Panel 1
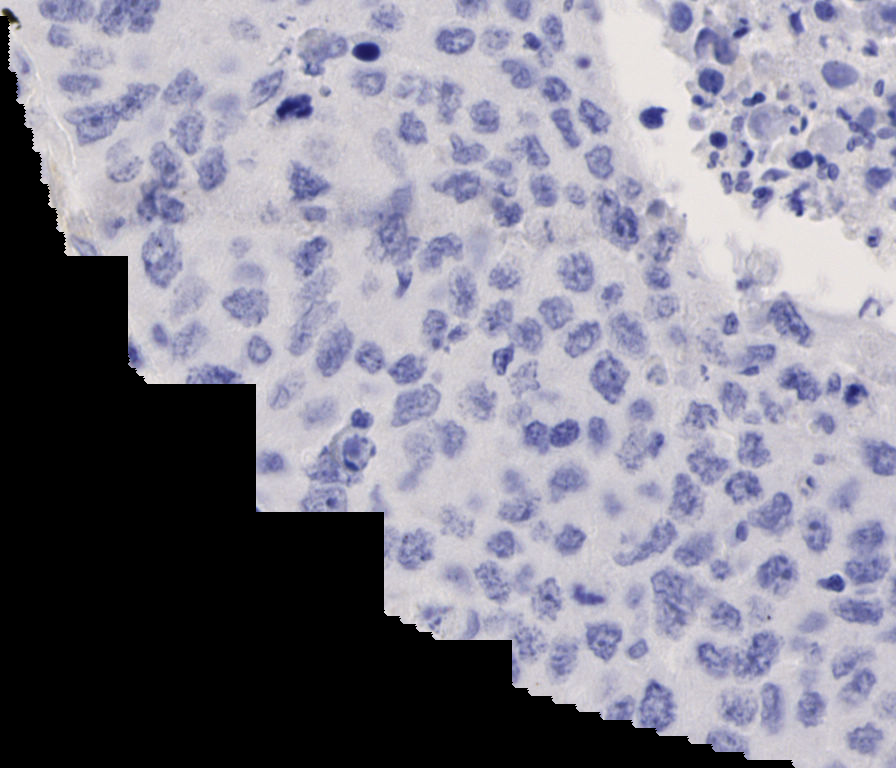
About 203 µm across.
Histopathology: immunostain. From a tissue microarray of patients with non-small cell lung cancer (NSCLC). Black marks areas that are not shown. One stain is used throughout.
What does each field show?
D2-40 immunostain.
Tumor.
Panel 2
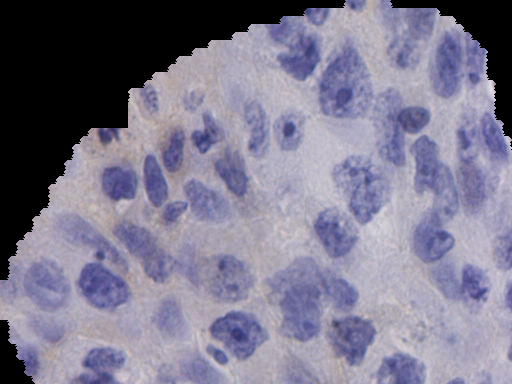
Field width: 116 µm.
Tumor.
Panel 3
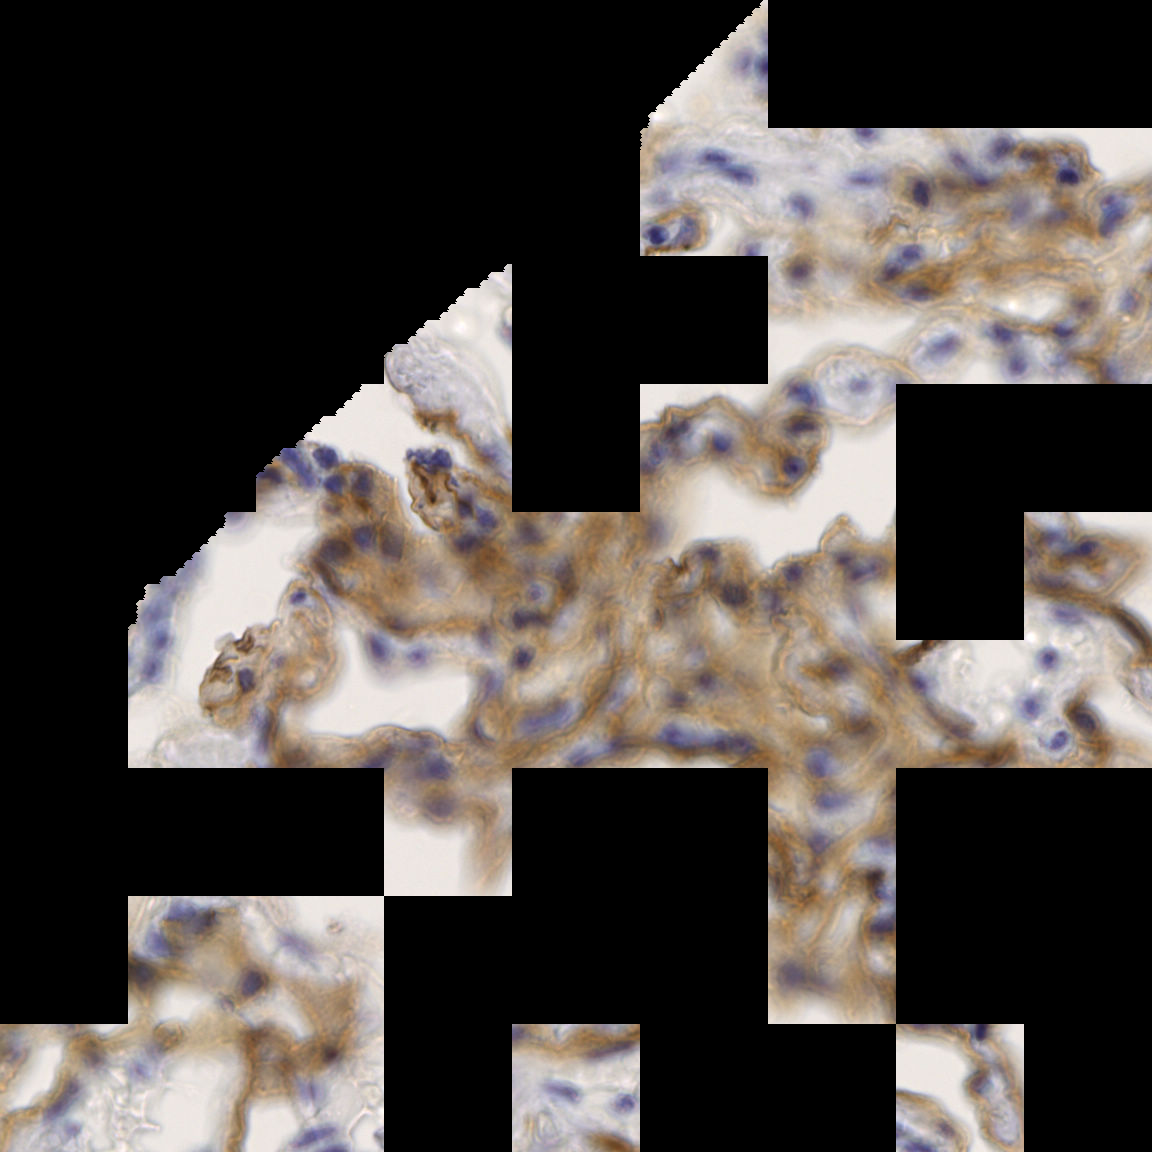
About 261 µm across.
Alveoli.
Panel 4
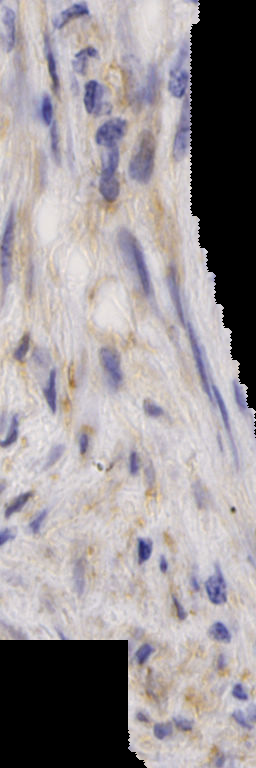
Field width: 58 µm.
Stromal tissue.